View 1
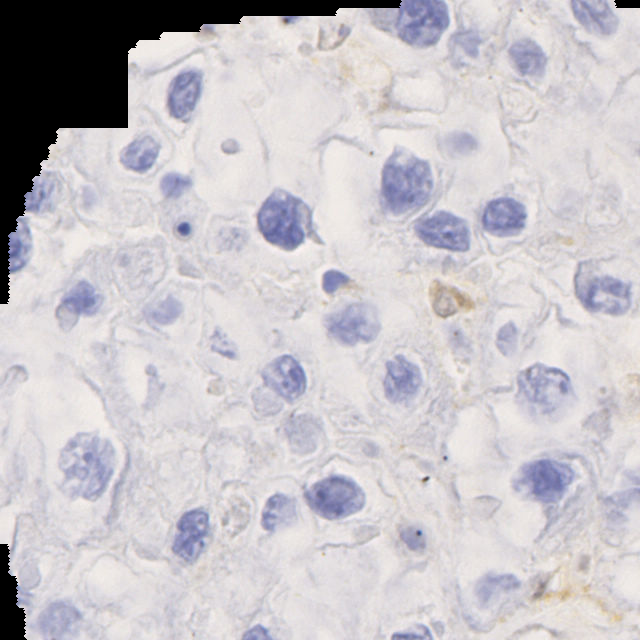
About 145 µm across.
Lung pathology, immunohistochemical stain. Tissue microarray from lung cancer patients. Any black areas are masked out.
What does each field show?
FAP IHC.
Tumor cells.
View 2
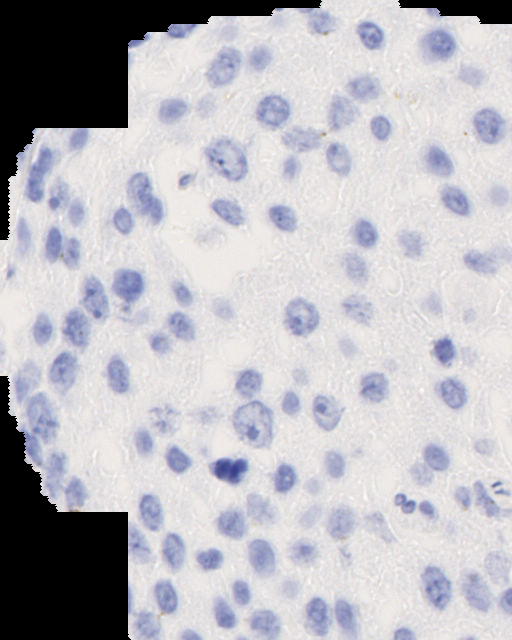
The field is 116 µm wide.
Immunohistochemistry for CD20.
Tumor cells.
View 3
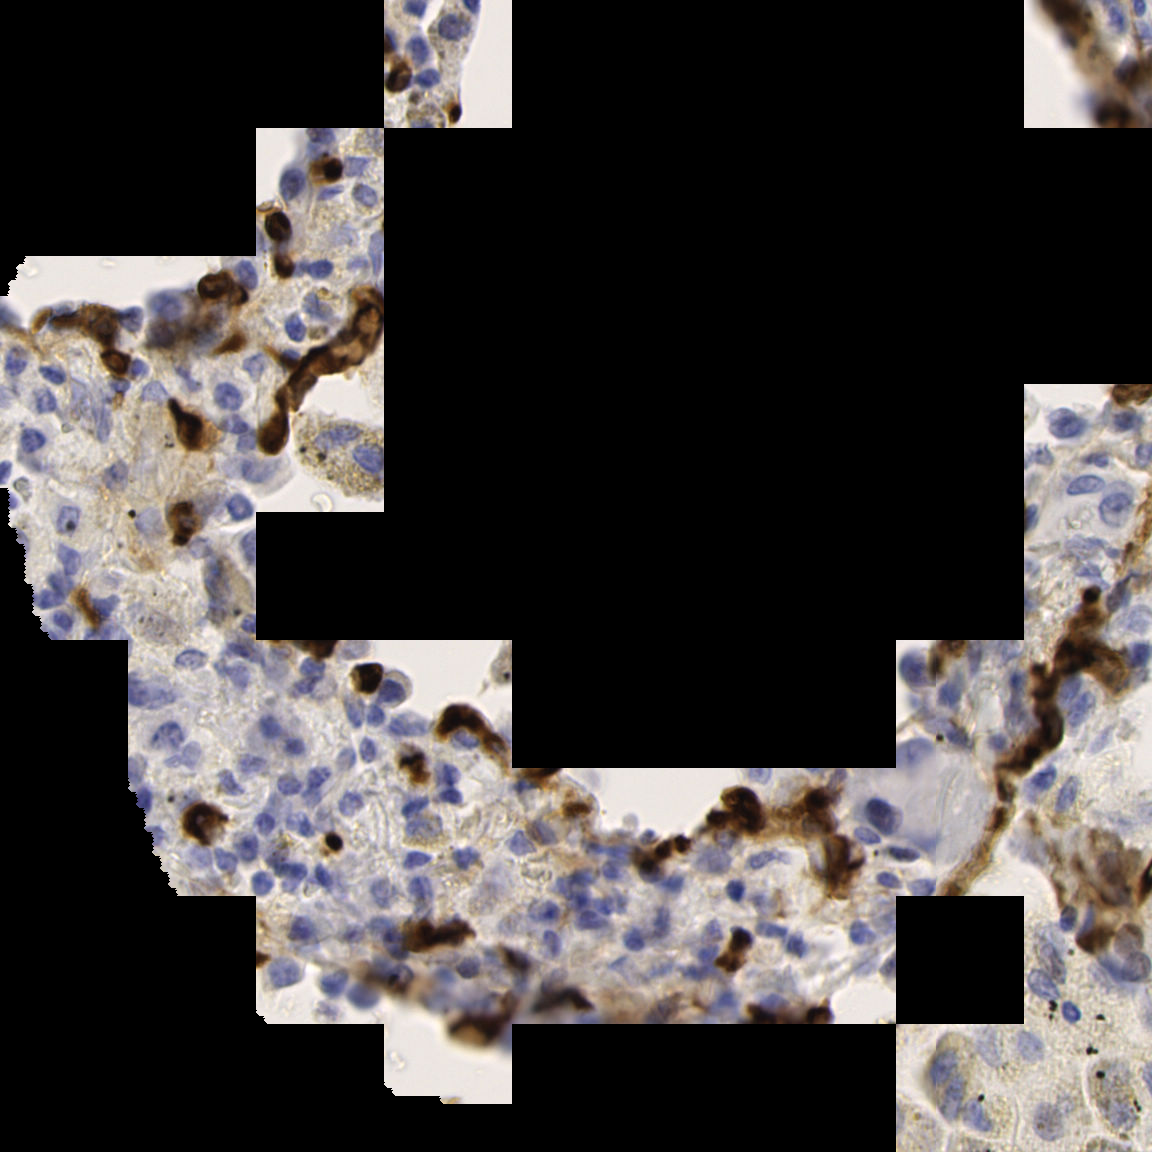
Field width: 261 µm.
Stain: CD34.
Alveolar tissue.
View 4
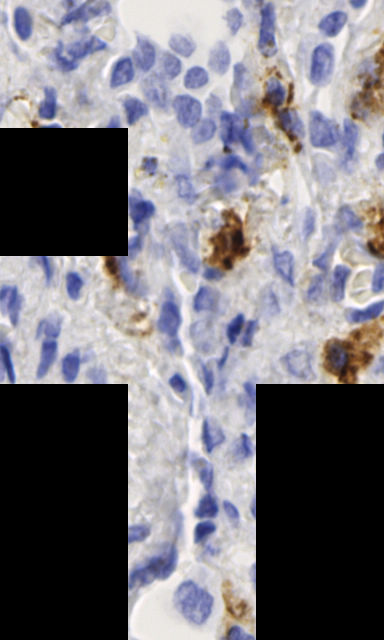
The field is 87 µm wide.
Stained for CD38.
Alveolar tissue.